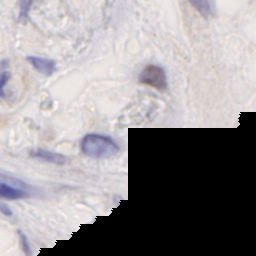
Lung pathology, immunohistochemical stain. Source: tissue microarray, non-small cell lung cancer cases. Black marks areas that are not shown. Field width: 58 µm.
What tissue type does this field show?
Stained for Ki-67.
Stromal tissue.